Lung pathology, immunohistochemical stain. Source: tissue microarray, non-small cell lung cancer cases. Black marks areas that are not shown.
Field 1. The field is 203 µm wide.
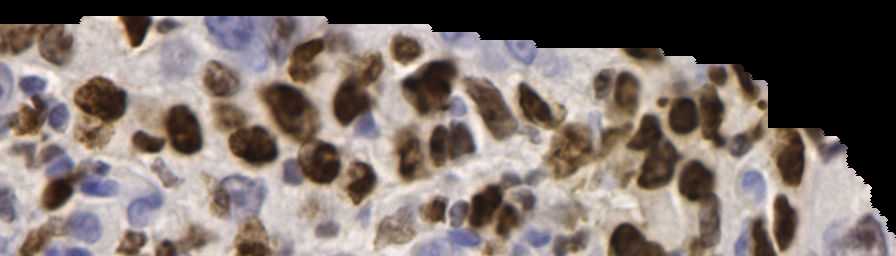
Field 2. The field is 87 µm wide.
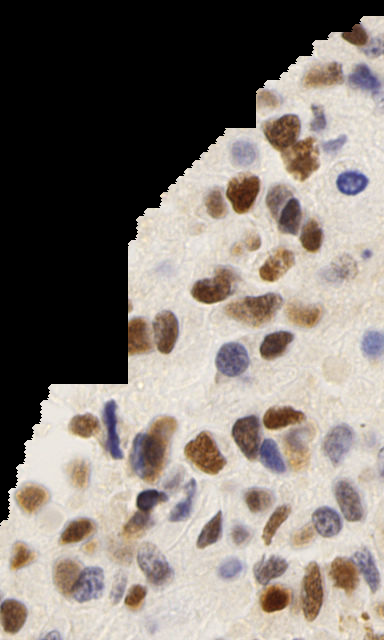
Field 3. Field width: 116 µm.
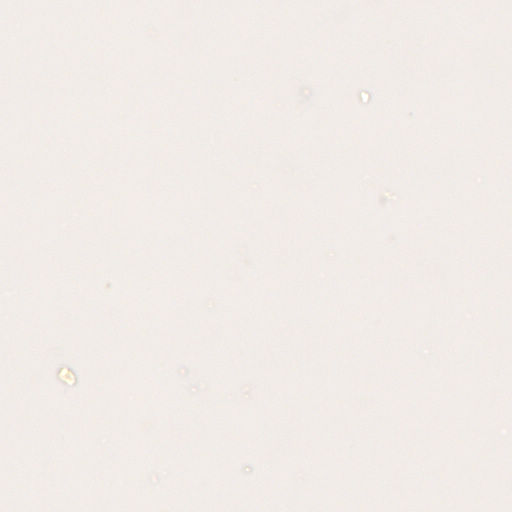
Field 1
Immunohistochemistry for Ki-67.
{"tissue": "tumor"}
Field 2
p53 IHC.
{"tissue": "tumor"}
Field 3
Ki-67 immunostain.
{"tissue": "background"}